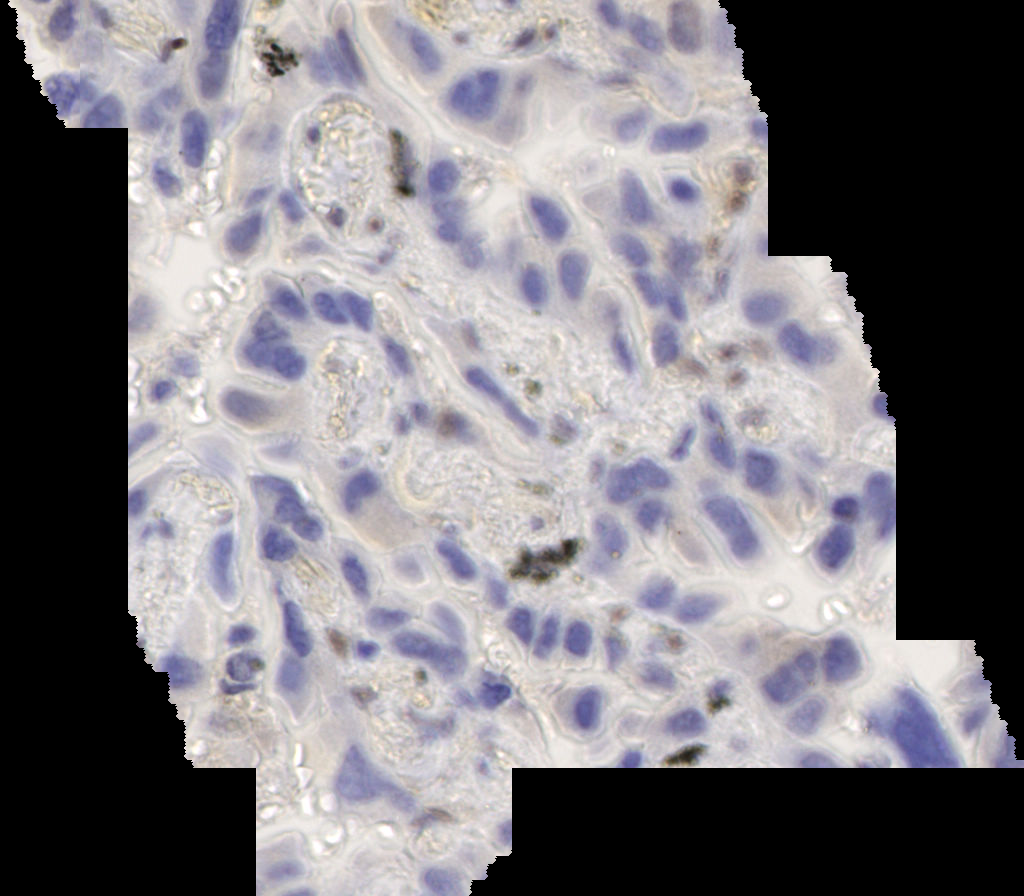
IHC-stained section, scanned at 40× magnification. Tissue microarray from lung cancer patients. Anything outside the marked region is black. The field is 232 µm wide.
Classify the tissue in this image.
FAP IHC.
Tumor cells.